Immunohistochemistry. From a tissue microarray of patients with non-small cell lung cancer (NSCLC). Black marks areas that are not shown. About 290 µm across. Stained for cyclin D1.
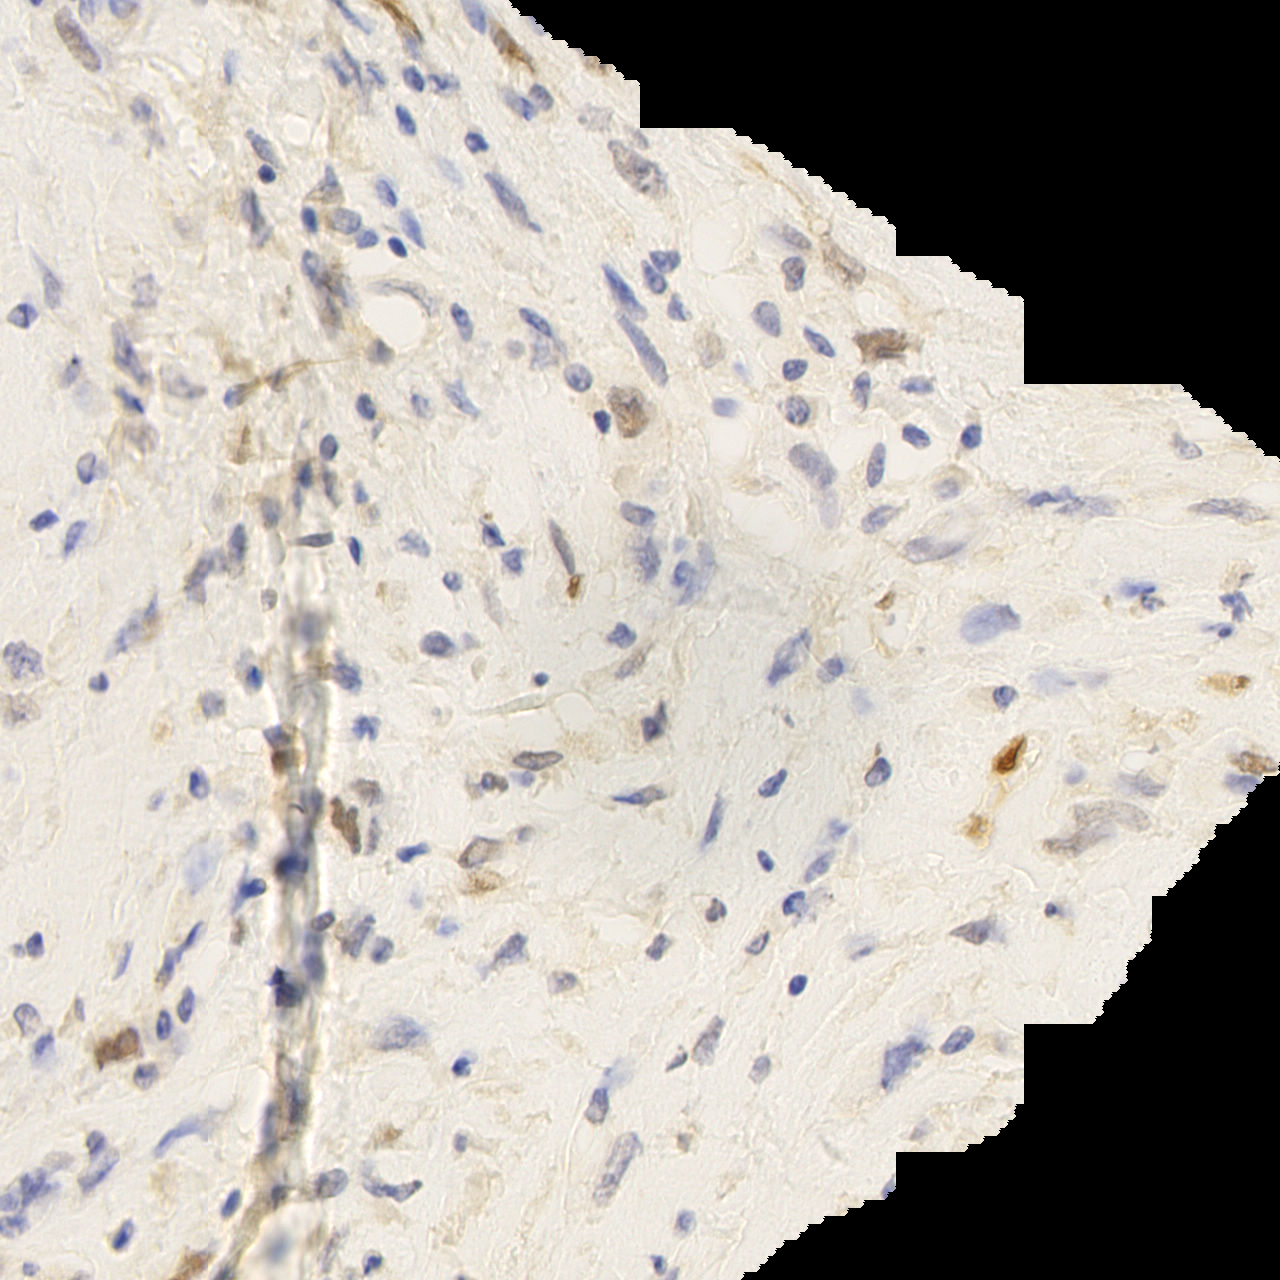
Tissue: stroma